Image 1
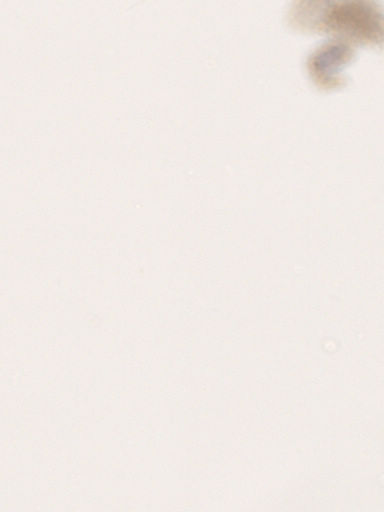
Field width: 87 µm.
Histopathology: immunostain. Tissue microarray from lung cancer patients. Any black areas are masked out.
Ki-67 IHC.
Tissue type: background.
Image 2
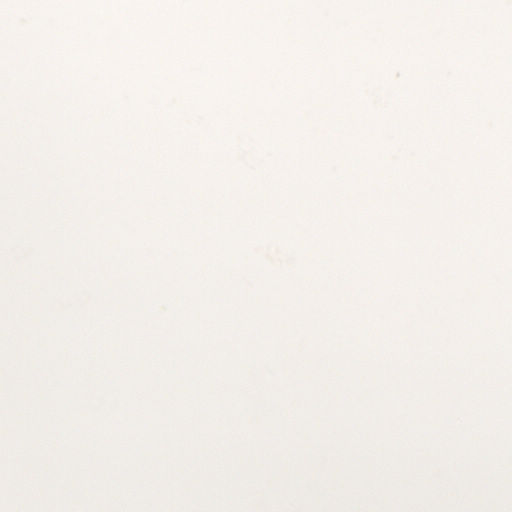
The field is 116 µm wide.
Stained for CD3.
Background.
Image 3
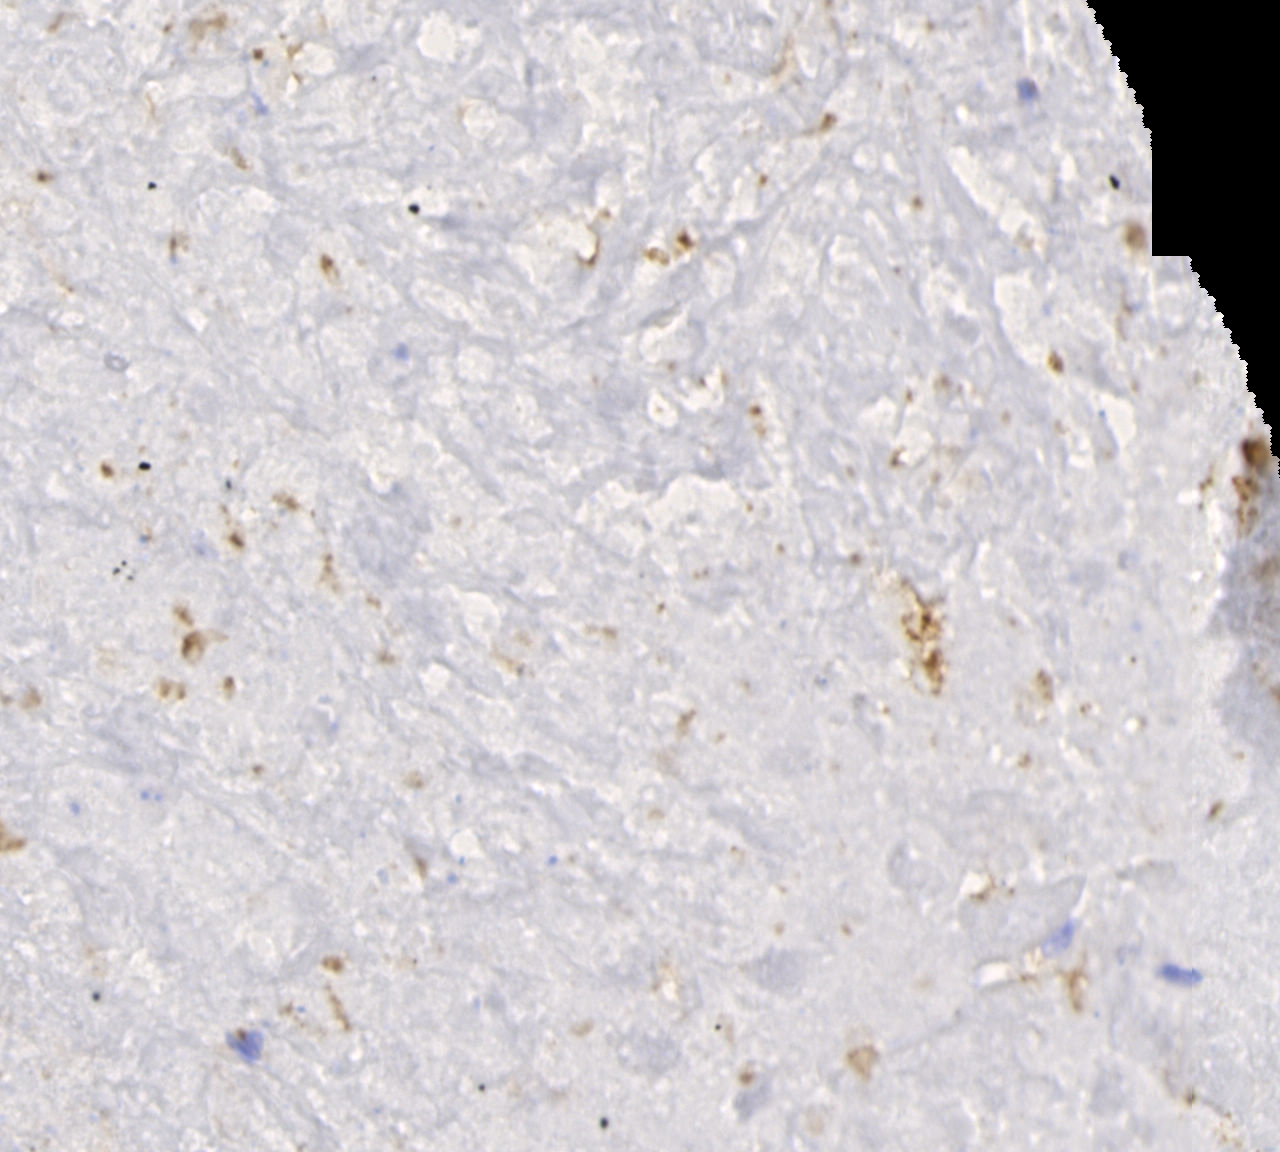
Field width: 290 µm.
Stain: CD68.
Necrotic tissue.